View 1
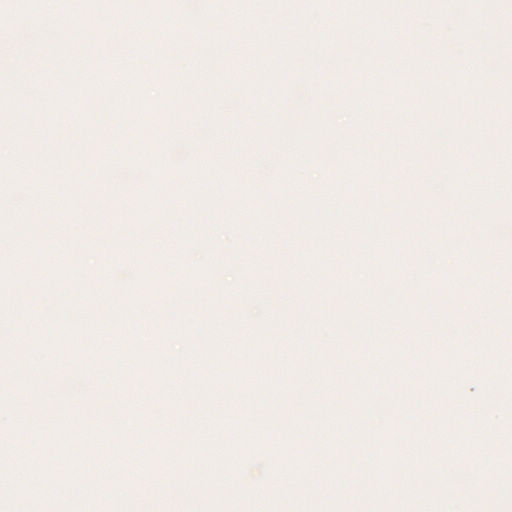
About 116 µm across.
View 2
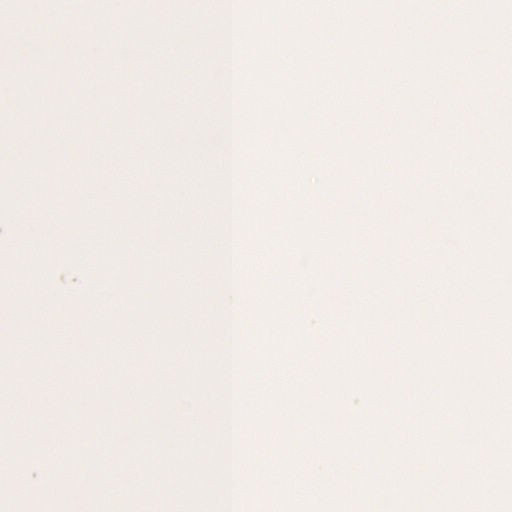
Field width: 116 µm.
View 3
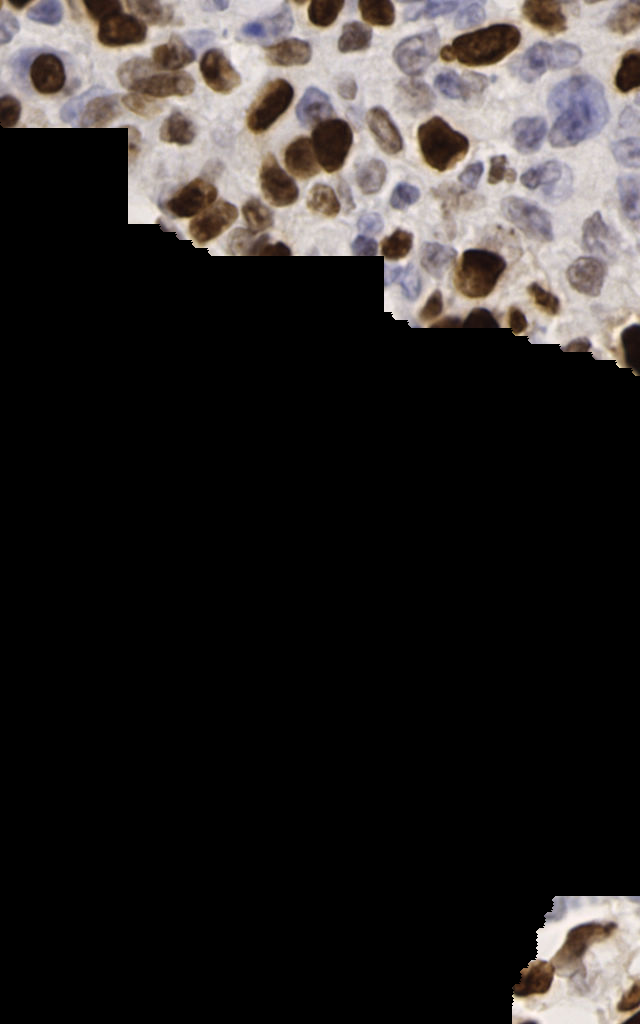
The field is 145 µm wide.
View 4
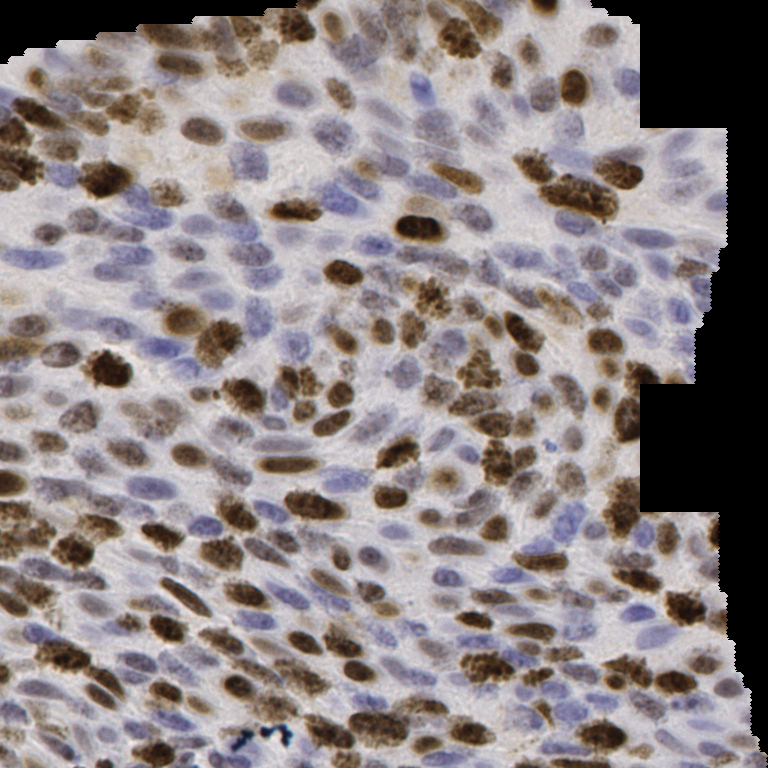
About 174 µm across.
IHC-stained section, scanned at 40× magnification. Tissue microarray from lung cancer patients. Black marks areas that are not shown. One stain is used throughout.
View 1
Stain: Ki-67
Tissue: background
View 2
Tissue: background
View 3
Tissue: tumor
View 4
Tissue: tumor